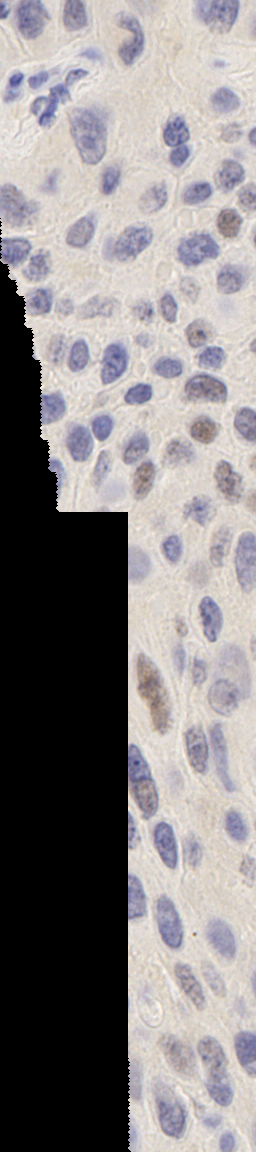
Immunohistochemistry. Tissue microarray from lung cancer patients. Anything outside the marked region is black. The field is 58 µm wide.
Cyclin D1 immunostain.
Predominantly tumor tissue.